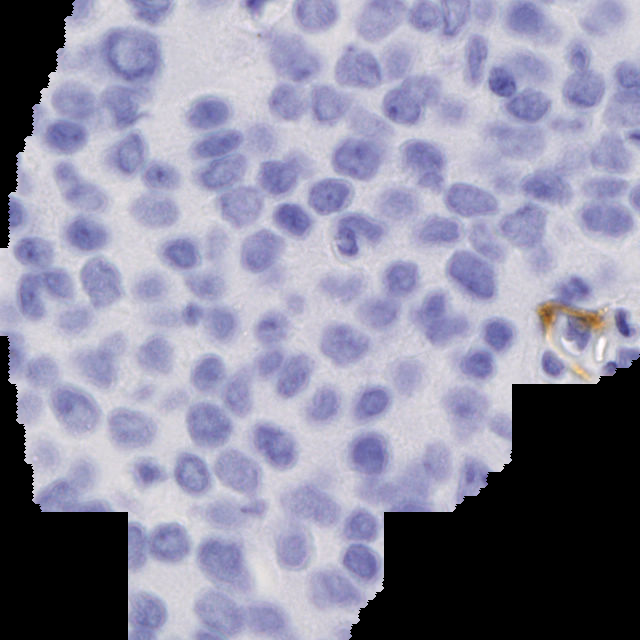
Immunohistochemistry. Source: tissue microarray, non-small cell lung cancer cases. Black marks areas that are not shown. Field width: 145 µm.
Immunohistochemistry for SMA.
Tumor.